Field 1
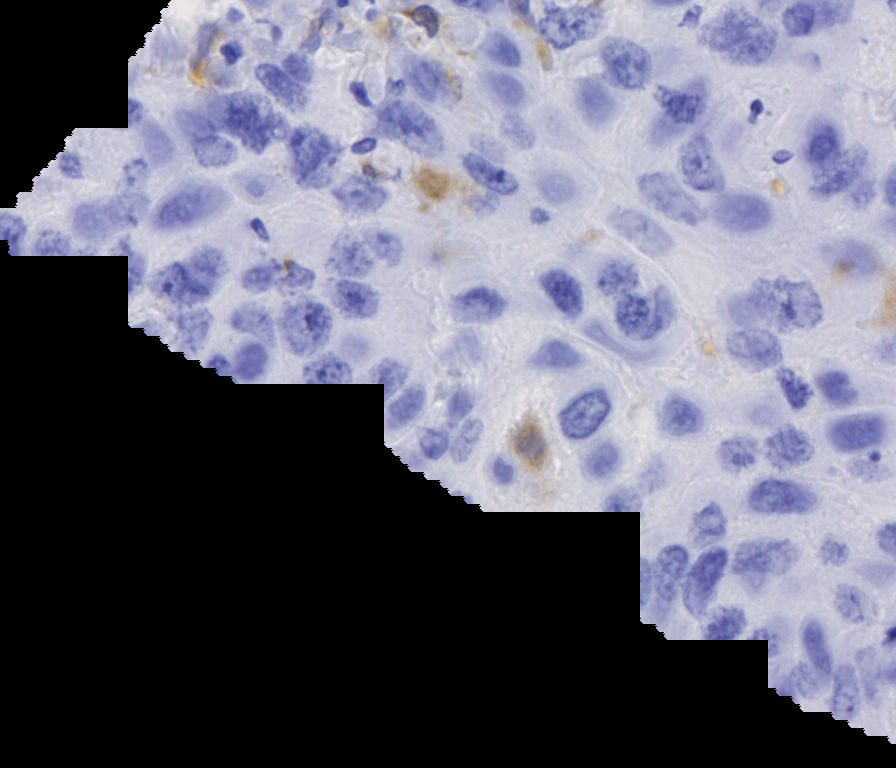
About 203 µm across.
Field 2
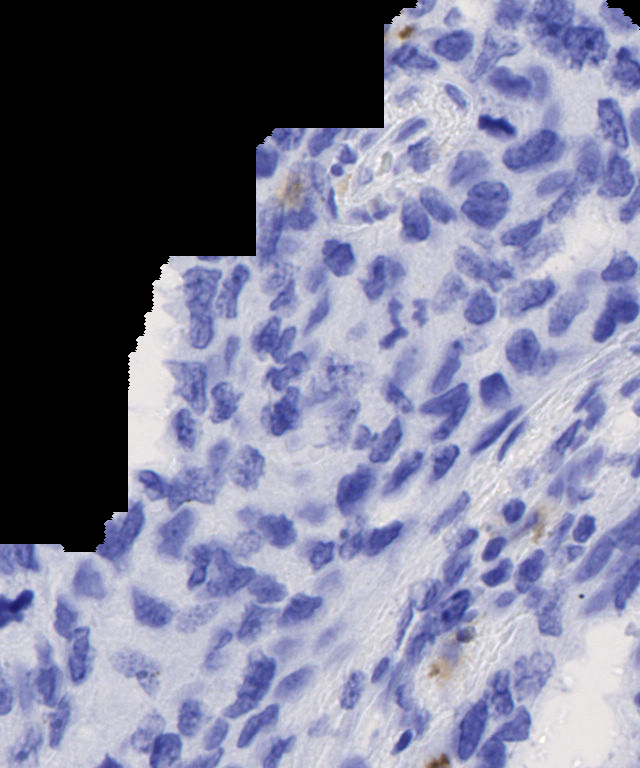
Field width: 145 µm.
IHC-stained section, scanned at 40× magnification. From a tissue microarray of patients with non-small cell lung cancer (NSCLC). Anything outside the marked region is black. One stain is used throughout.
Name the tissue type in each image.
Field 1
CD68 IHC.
Tumor tissue.
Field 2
Tumor tissue.